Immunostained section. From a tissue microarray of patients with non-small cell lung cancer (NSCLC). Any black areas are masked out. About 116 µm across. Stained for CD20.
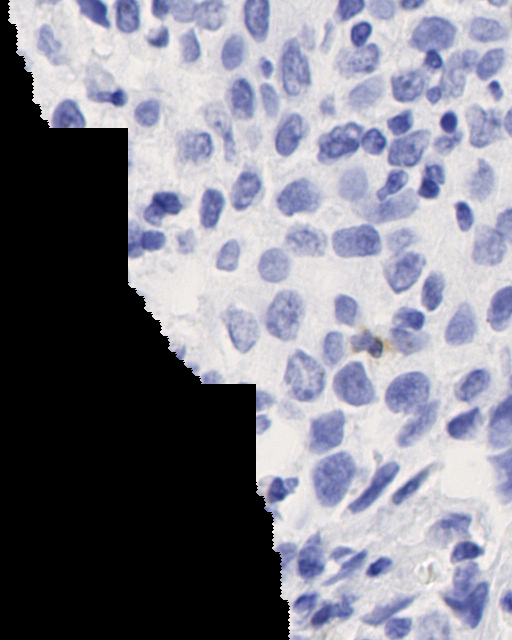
The field consists mainly of tumor tissue.